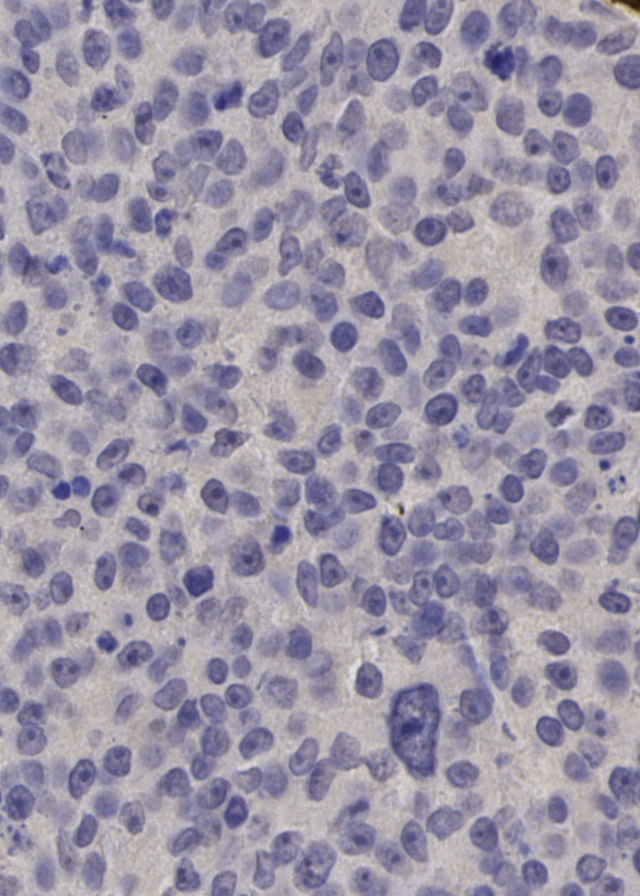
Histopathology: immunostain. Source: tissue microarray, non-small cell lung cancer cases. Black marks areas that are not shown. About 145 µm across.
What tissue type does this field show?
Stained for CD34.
Tumor.